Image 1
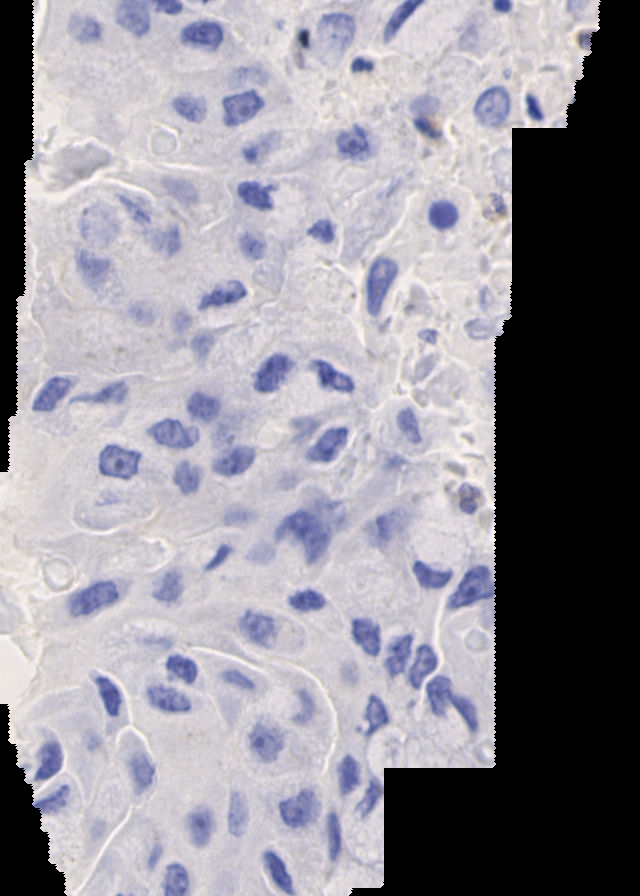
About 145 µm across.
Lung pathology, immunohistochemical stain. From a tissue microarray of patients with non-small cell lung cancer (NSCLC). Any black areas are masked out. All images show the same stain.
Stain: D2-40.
{"tissue": "tumor"}
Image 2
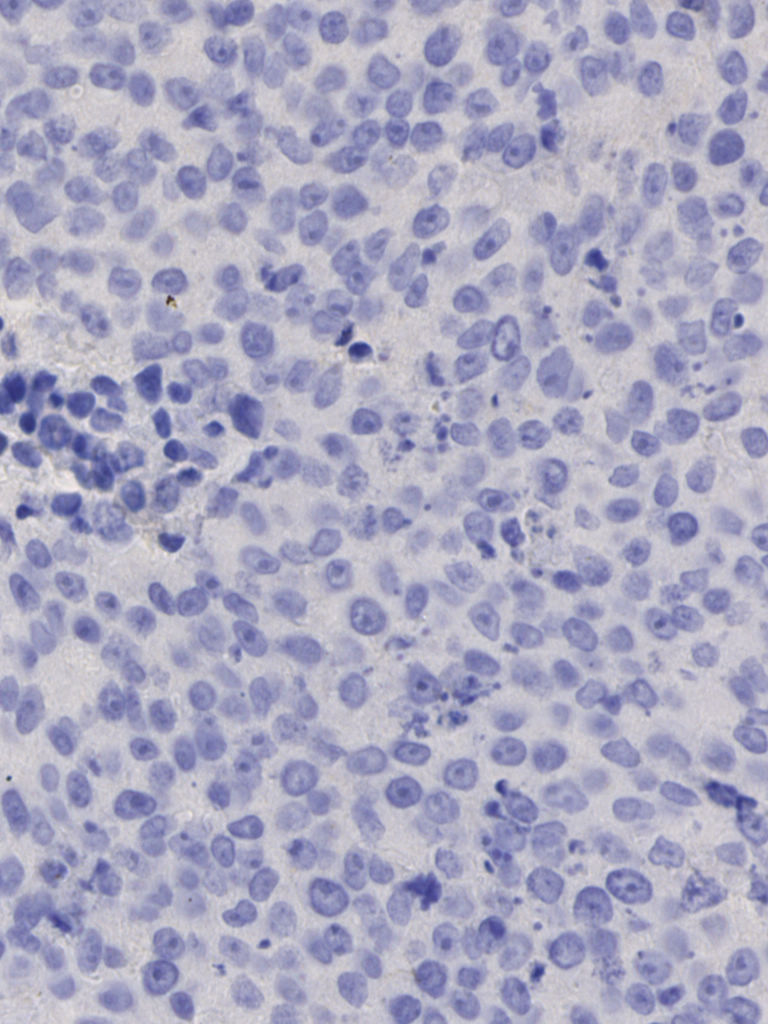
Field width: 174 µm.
{"tissue": "tumor"}
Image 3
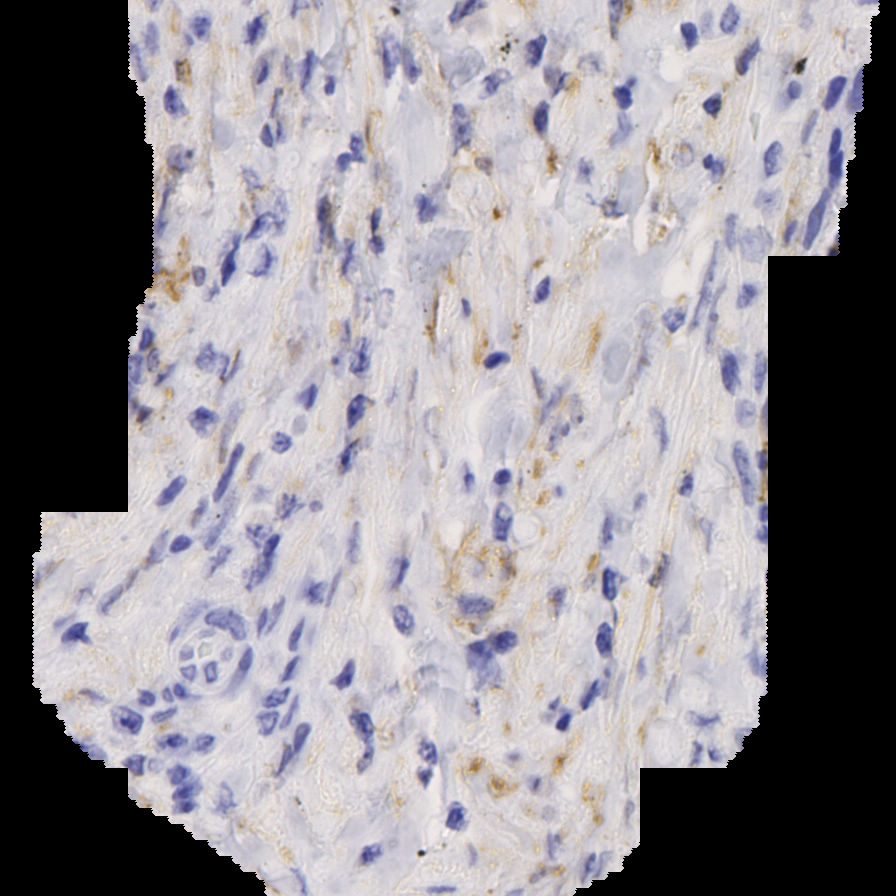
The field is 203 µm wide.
{"tissue": "stroma"}
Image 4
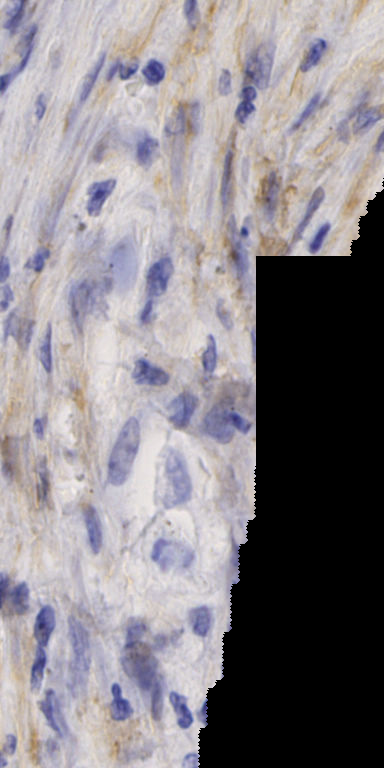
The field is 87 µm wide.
{"tissue": "stroma"}